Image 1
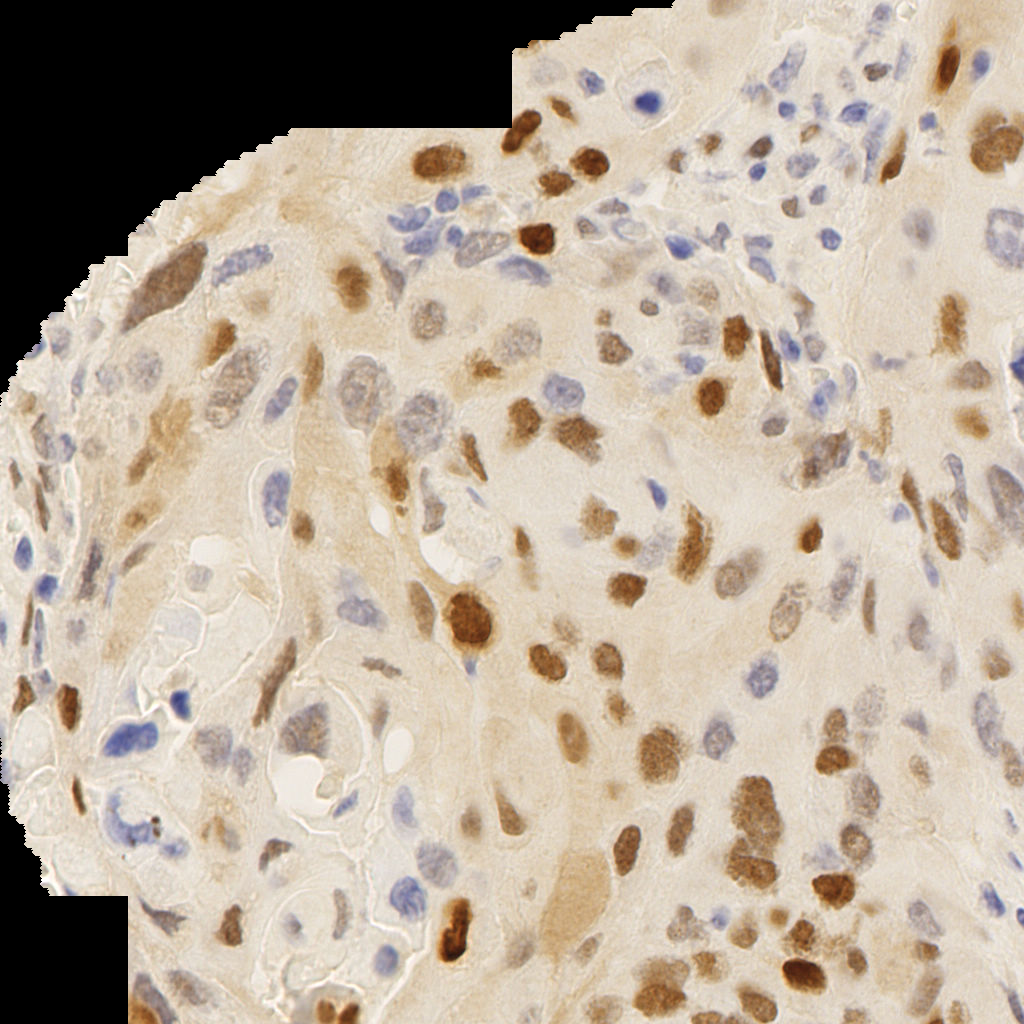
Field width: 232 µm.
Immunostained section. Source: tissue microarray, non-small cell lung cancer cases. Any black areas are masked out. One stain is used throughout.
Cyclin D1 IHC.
Tissue type: tumor tissue.
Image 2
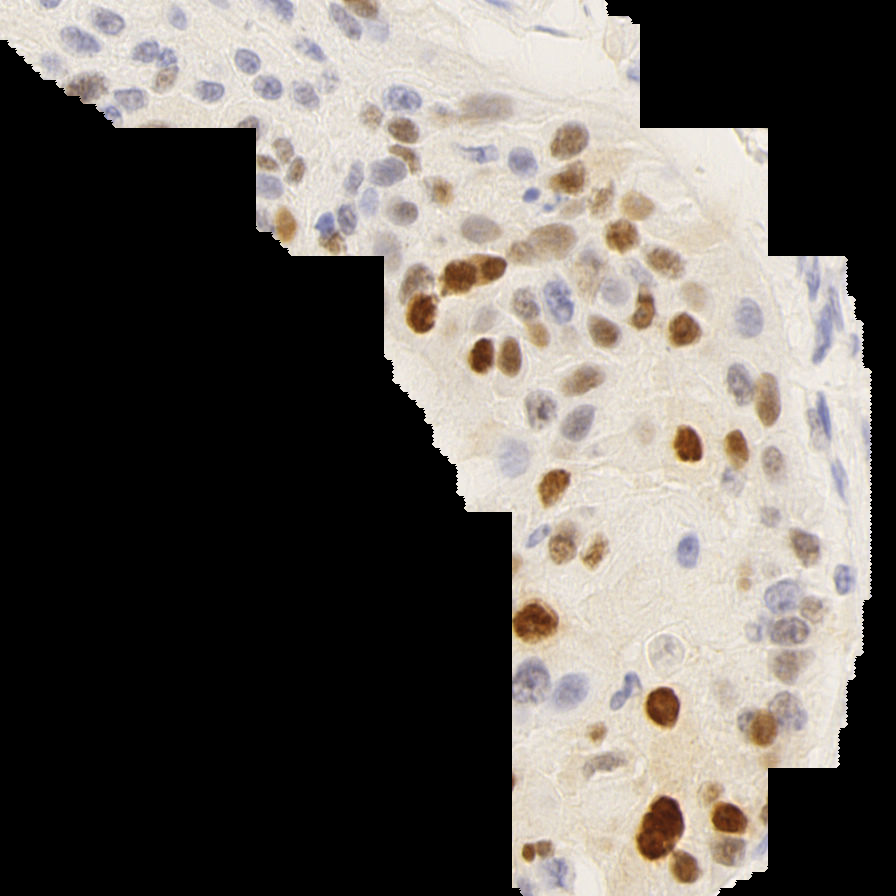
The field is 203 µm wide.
Tissue type: tumor tissue.